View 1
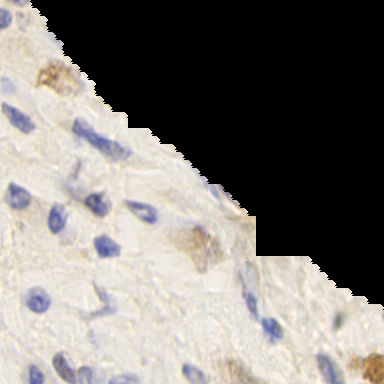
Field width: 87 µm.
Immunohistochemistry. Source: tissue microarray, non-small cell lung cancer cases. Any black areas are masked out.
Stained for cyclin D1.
Stroma.
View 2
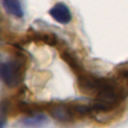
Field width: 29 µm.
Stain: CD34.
The region was marked as alveoli.
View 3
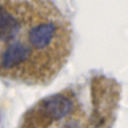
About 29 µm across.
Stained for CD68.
Alveoli.